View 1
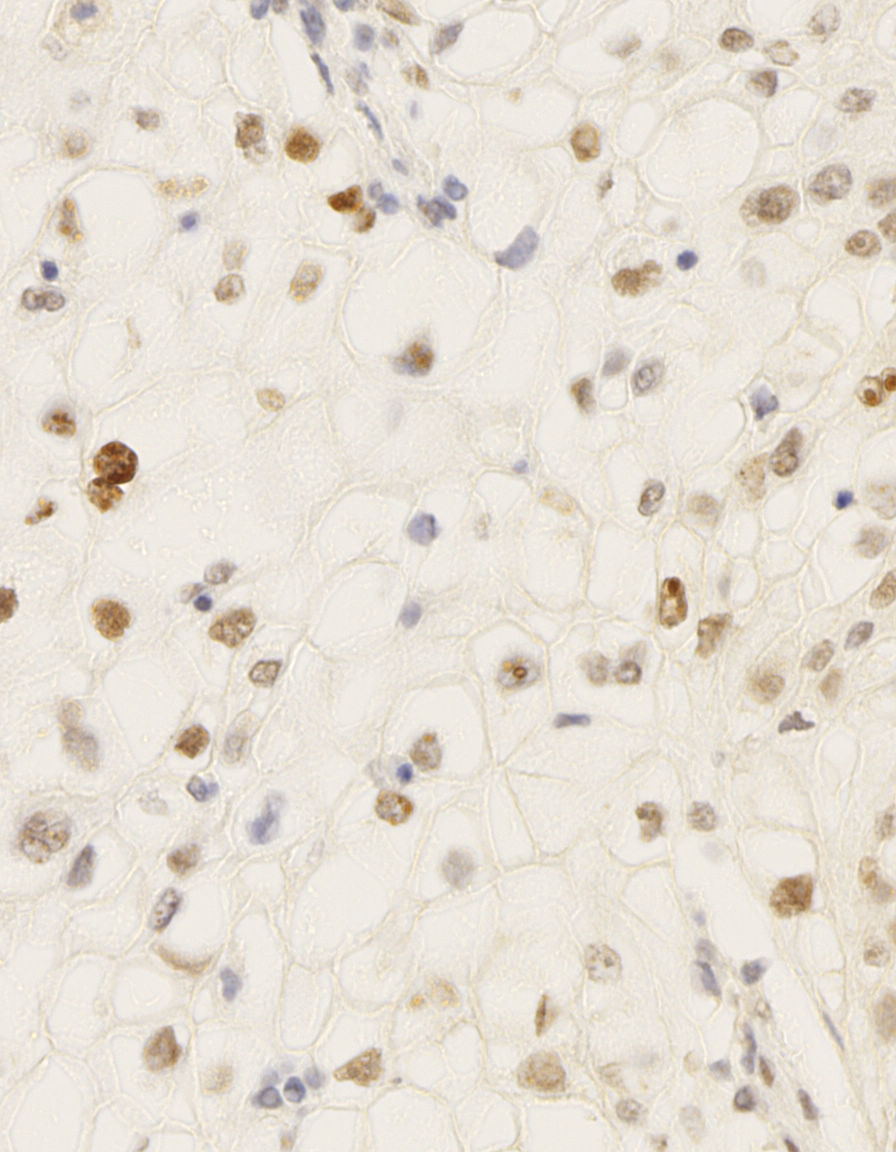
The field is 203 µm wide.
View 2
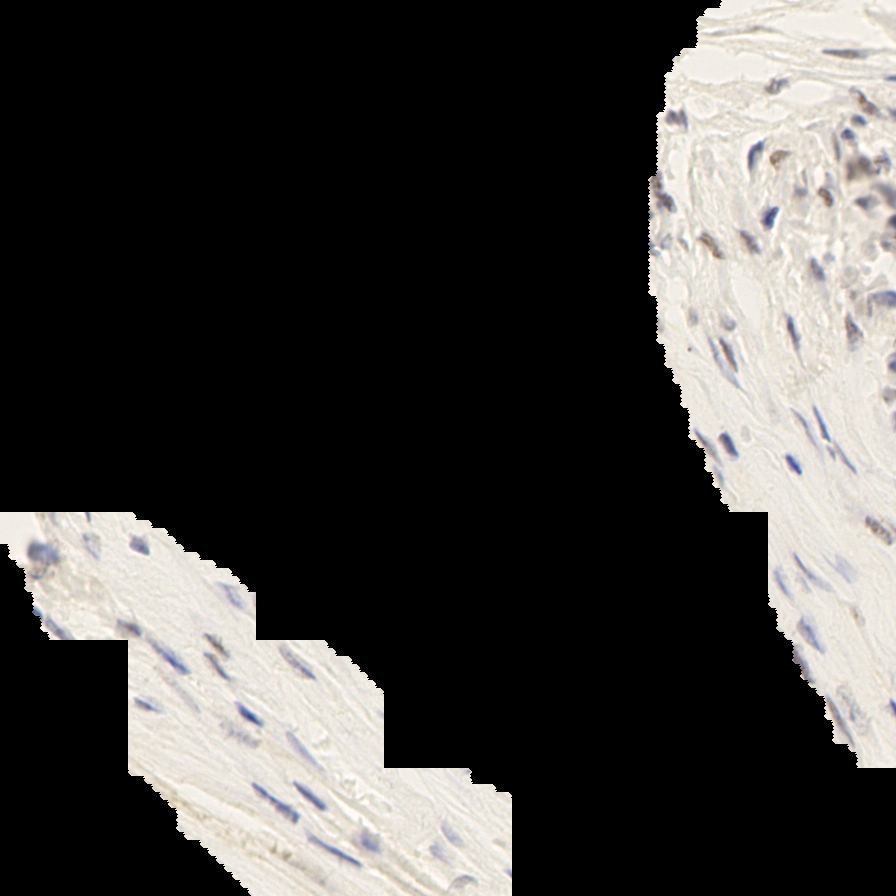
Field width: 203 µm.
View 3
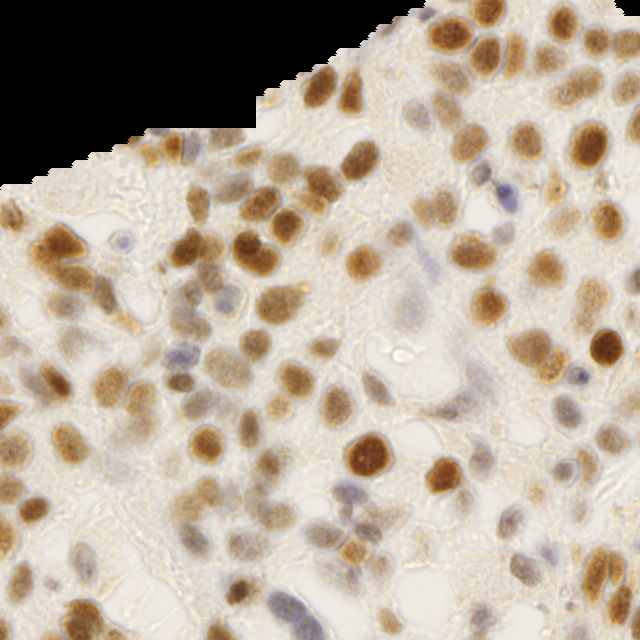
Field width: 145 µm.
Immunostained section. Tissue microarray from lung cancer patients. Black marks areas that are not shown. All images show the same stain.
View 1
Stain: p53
Tissue: tumor
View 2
Tissue: stroma
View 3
Tissue: tumor